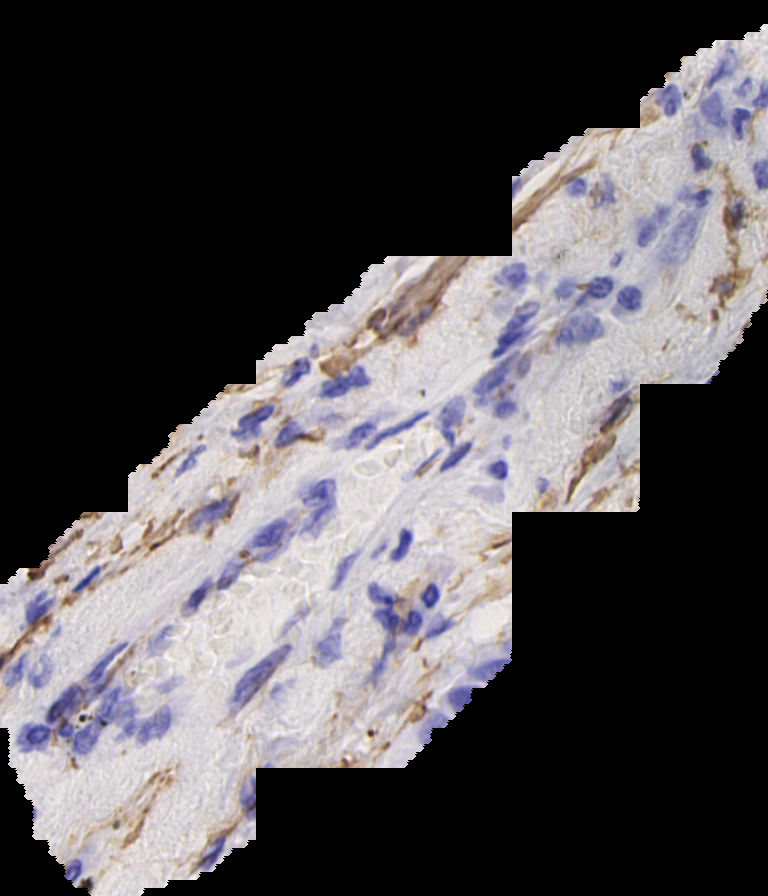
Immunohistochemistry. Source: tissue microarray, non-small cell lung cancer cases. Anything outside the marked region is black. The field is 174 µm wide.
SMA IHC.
This field shows stroma.